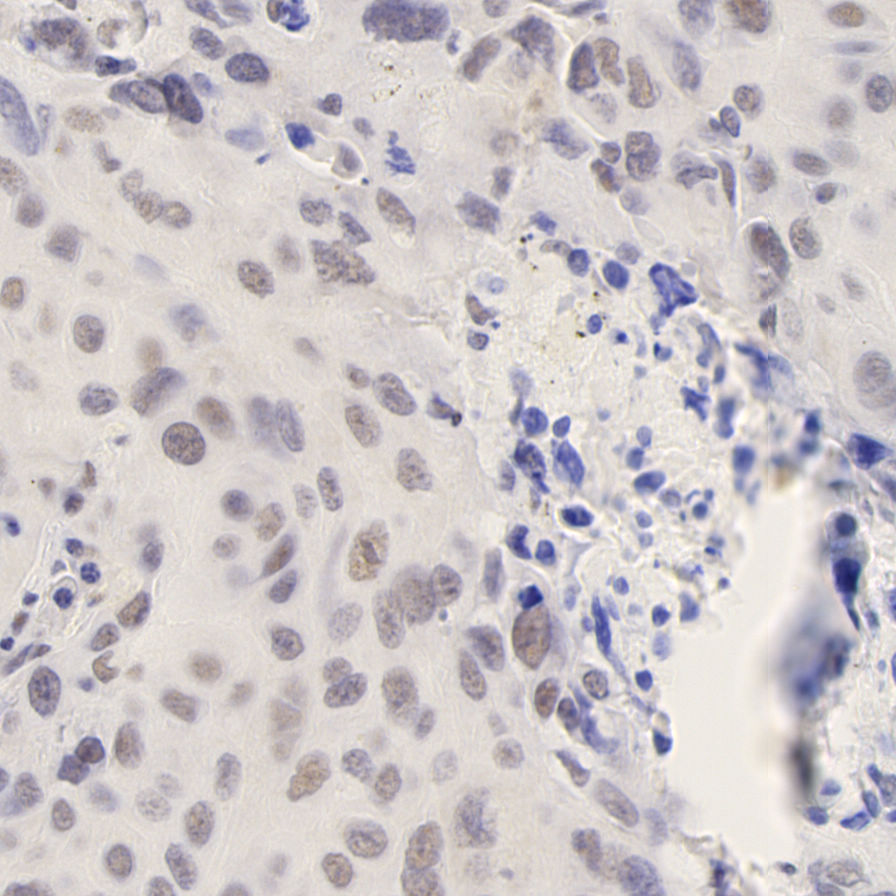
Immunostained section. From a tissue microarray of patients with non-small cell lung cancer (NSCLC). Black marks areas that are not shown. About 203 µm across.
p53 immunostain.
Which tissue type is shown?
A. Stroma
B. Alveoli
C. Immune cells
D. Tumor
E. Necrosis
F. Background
D. Tumor